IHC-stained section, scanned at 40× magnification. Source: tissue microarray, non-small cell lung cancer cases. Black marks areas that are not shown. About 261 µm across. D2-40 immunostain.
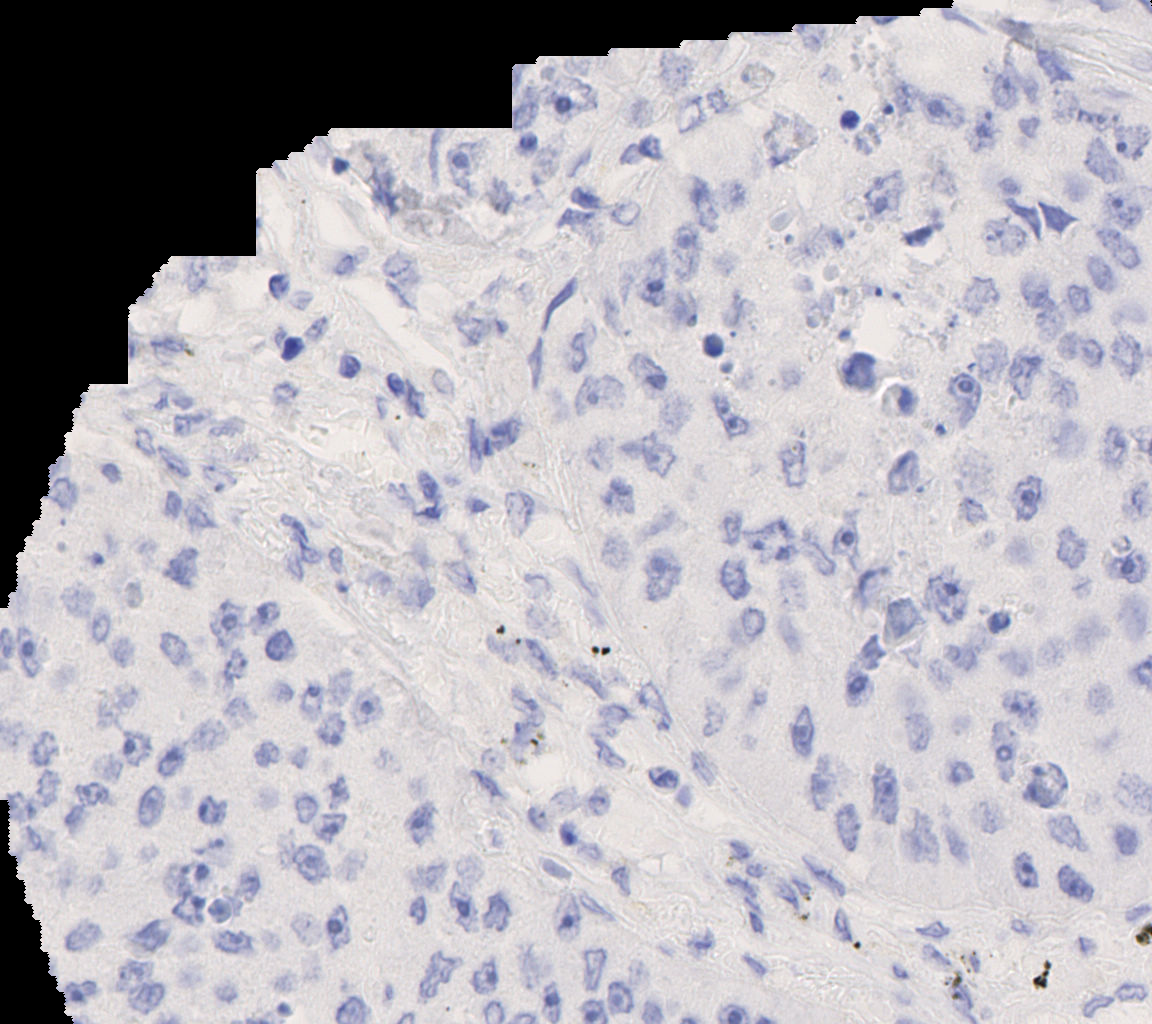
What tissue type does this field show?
Tumor.